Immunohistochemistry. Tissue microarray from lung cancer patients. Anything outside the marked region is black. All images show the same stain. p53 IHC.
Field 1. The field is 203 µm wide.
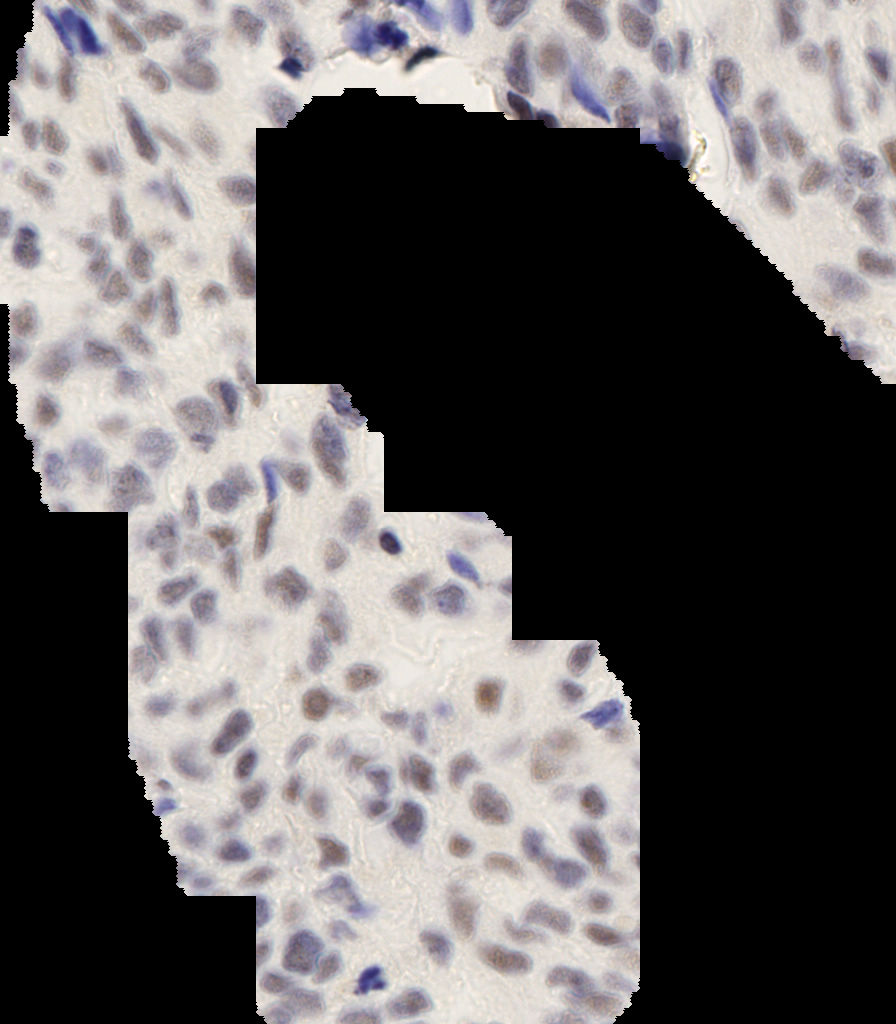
Tissue: tumor
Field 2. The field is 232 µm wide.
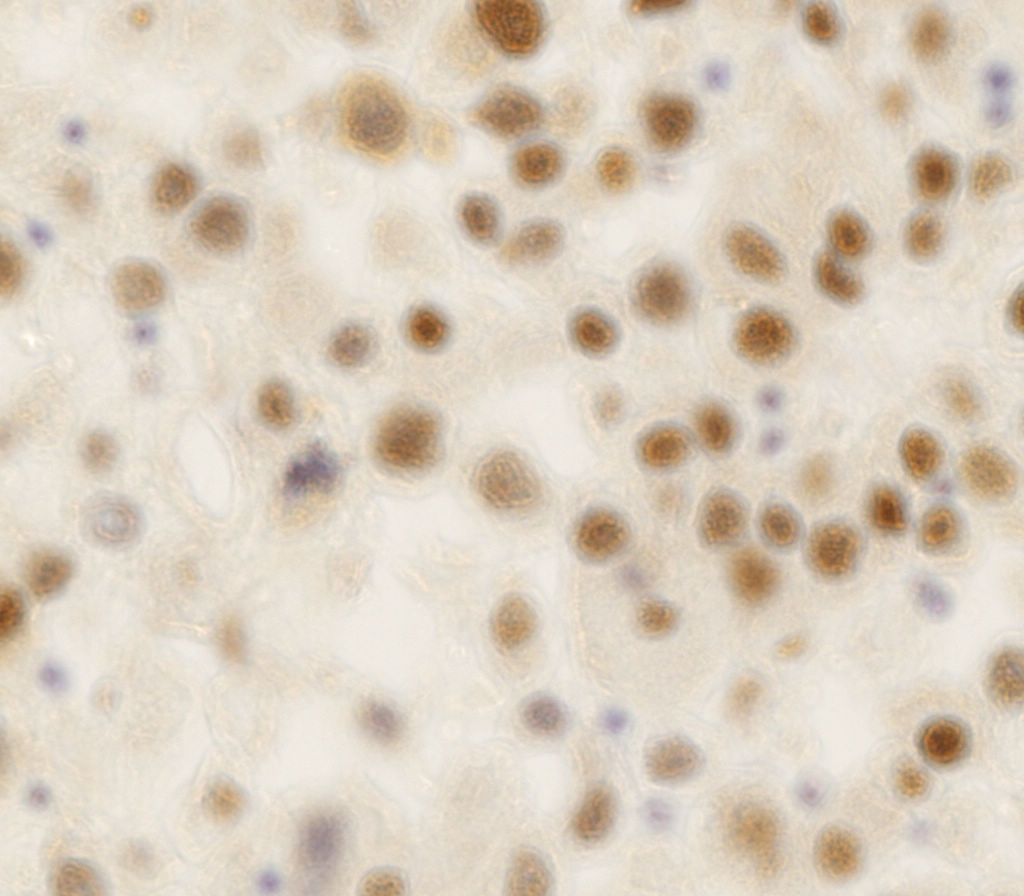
Tissue: tumor